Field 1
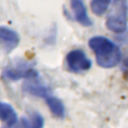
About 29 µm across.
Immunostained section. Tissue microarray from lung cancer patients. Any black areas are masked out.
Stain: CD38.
Alveoli.
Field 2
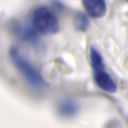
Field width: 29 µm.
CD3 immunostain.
The region was marked as alveoli.
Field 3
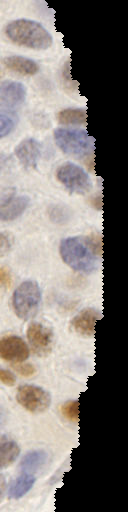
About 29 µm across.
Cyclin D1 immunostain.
The field consists mainly of tumor tissue.
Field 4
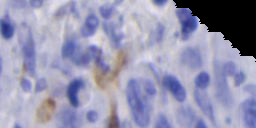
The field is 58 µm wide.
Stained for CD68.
This field shows tumor tissue.
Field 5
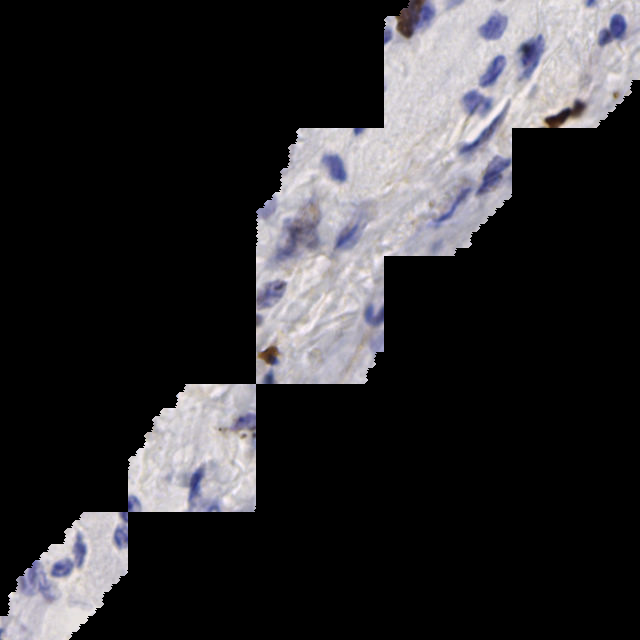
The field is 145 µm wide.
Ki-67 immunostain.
Predominantly stroma.
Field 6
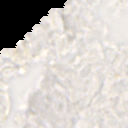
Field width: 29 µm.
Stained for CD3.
This field shows necrotic tissue.